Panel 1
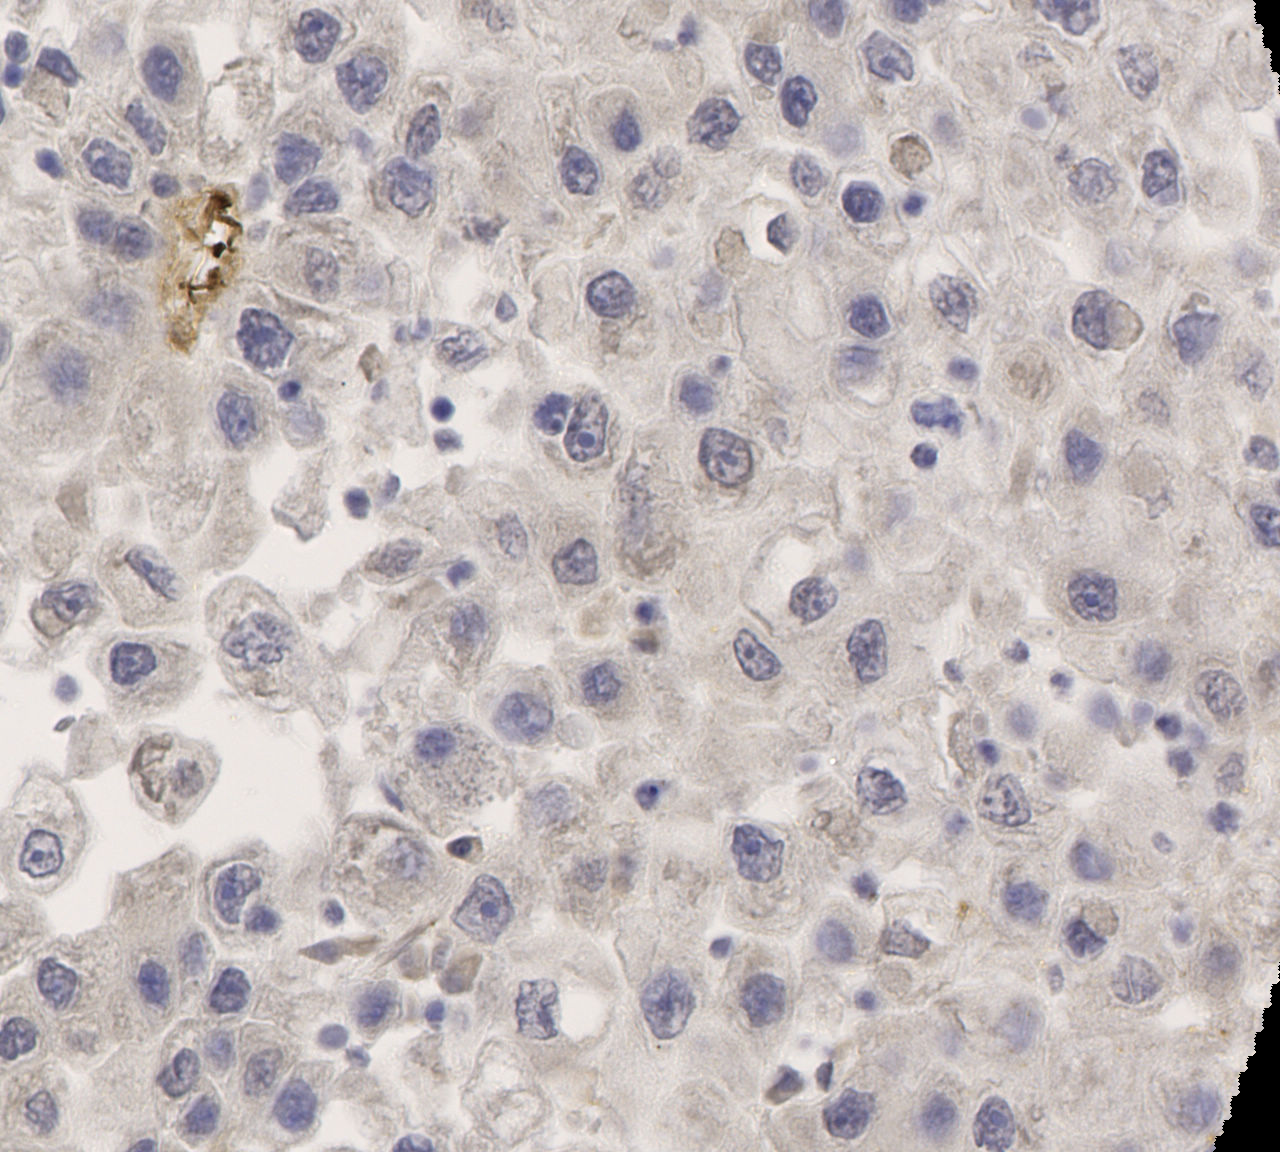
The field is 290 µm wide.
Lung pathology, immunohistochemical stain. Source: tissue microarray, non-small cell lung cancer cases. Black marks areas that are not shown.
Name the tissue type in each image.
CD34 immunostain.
Tumor tissue.
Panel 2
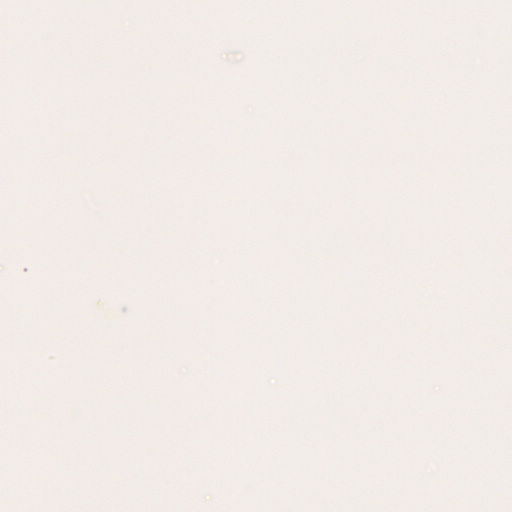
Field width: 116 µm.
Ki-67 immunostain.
Background.
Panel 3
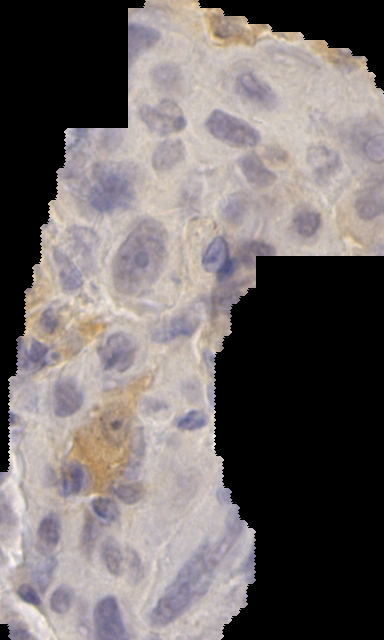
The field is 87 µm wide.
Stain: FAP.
Tumor tissue.
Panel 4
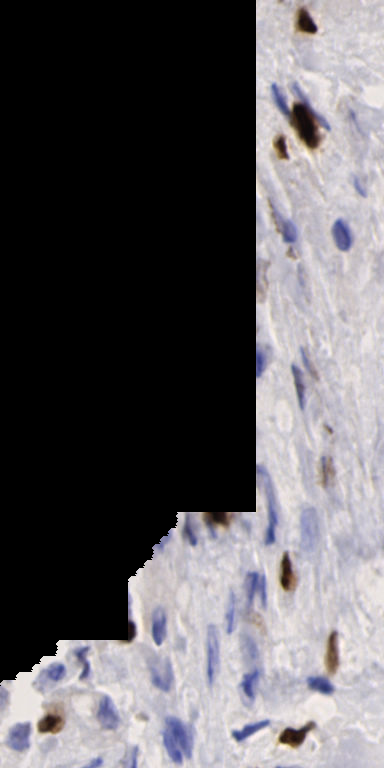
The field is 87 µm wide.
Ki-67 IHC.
Stromal tissue.